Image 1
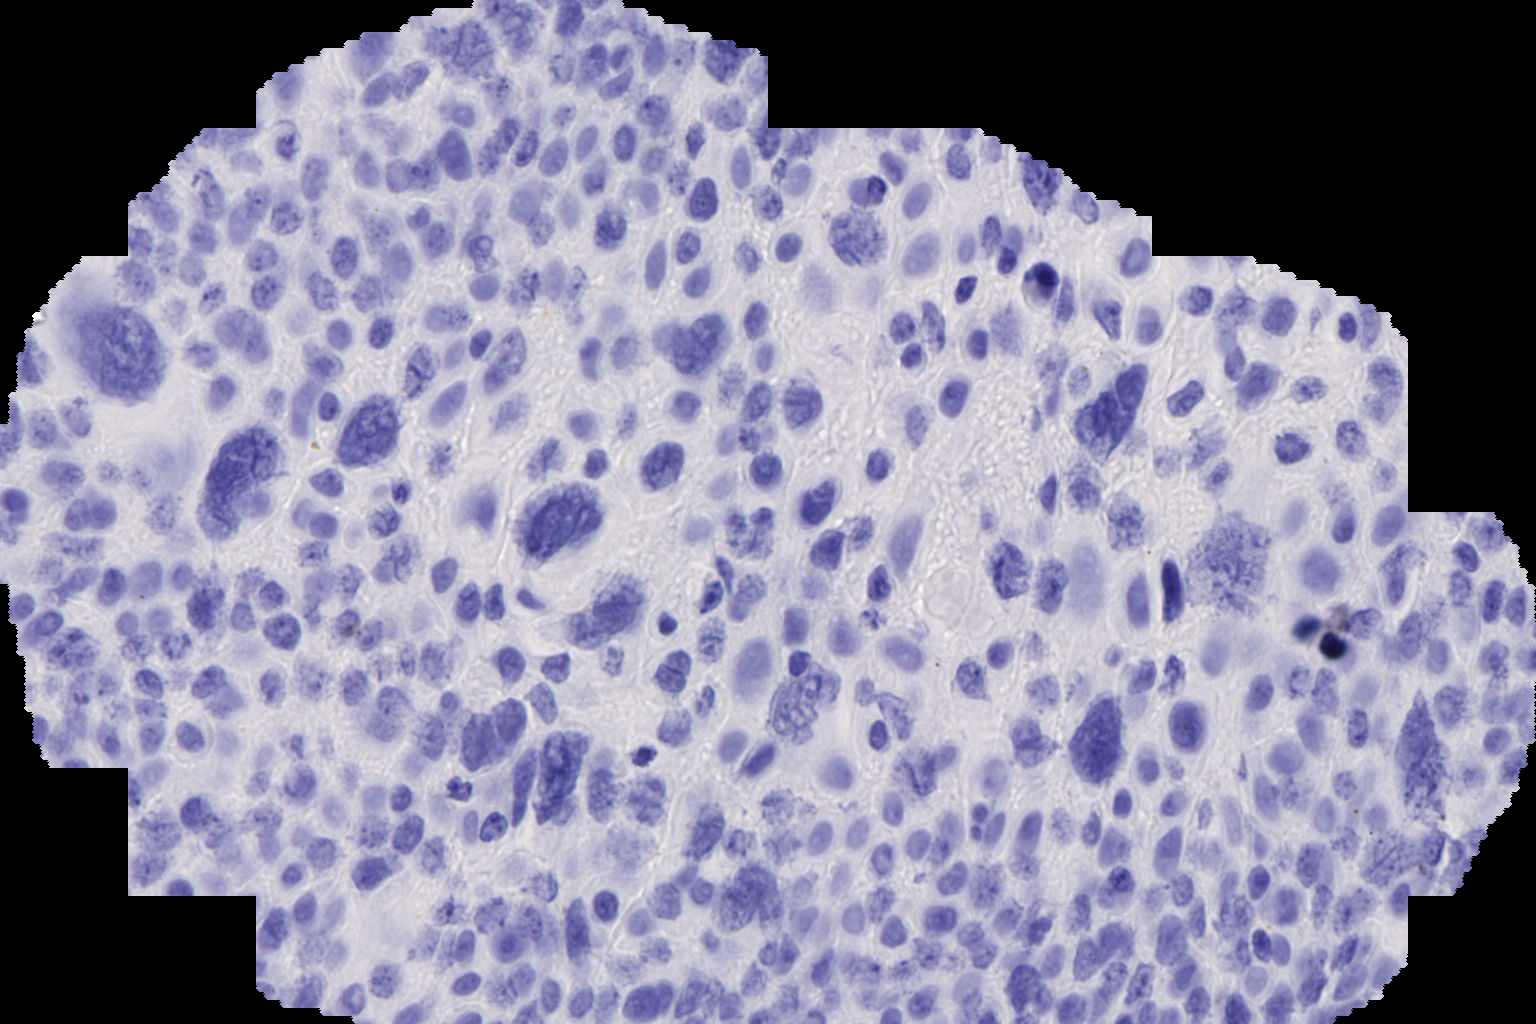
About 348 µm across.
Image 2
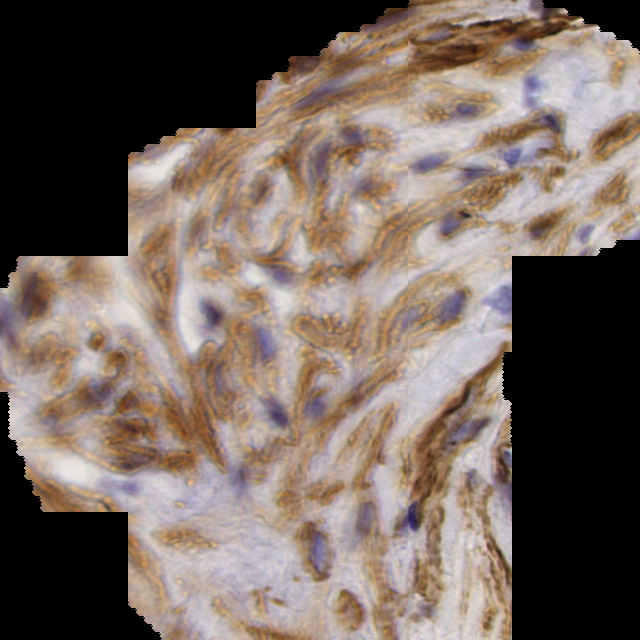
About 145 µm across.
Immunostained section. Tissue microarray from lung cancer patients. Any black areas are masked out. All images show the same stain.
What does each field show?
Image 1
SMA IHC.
Tumor tissue.
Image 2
Stroma.